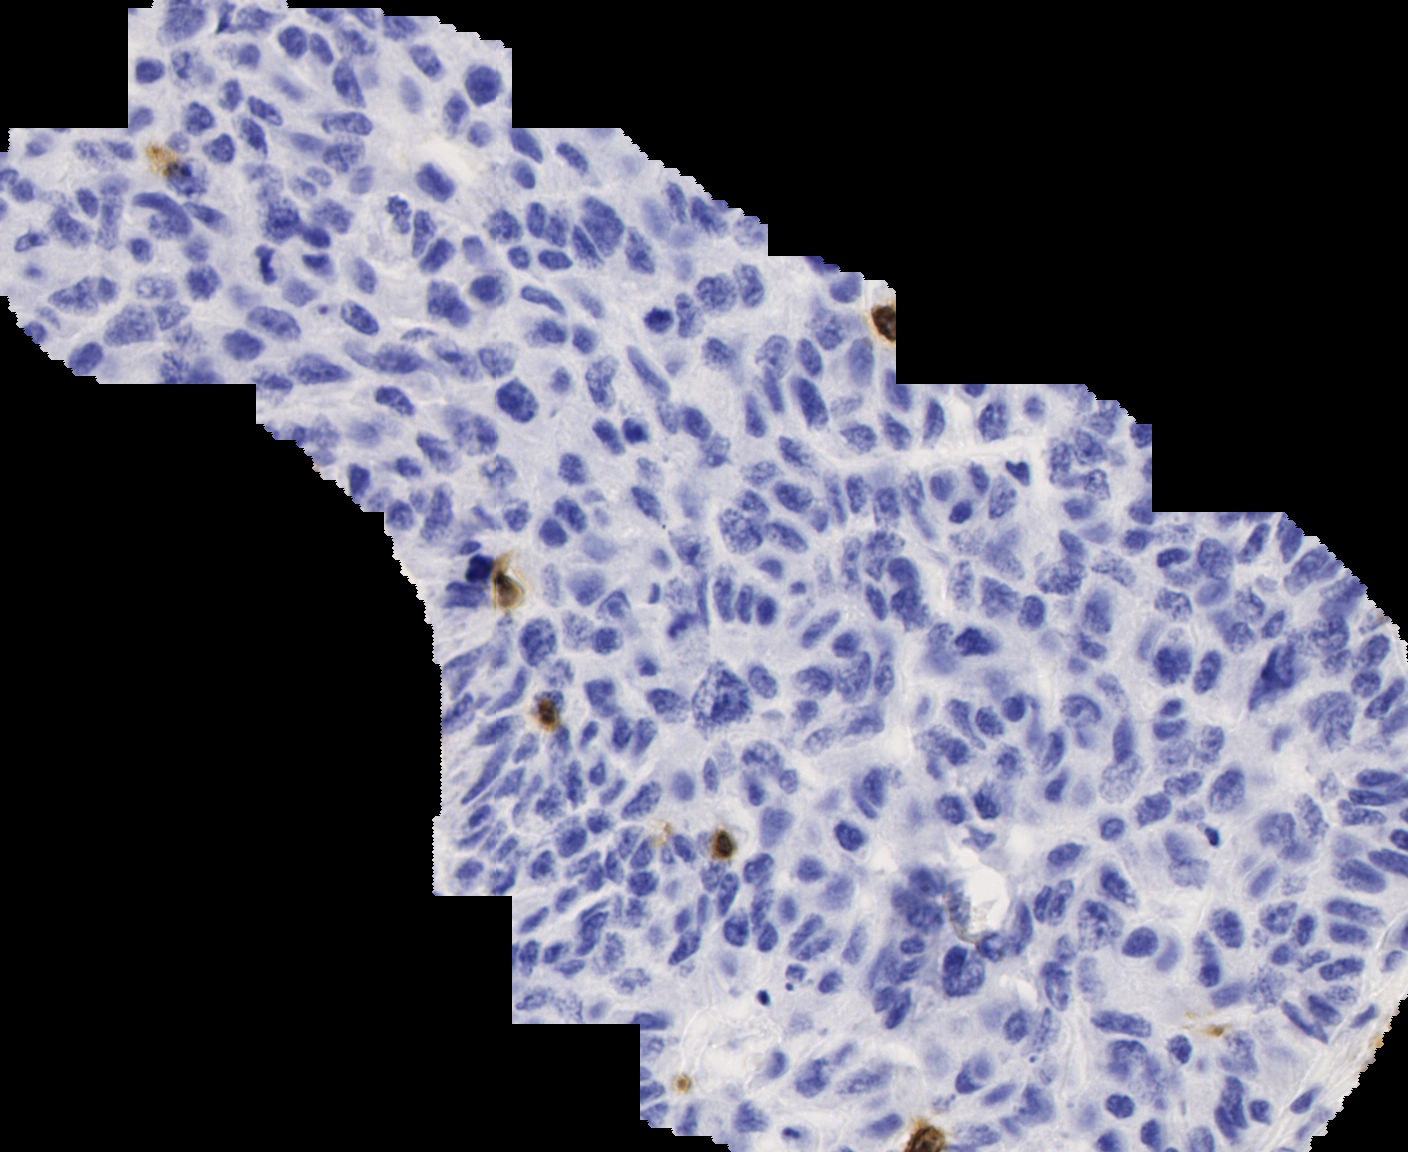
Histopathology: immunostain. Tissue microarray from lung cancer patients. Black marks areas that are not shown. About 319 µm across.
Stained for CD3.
Predominantly tumor cells.